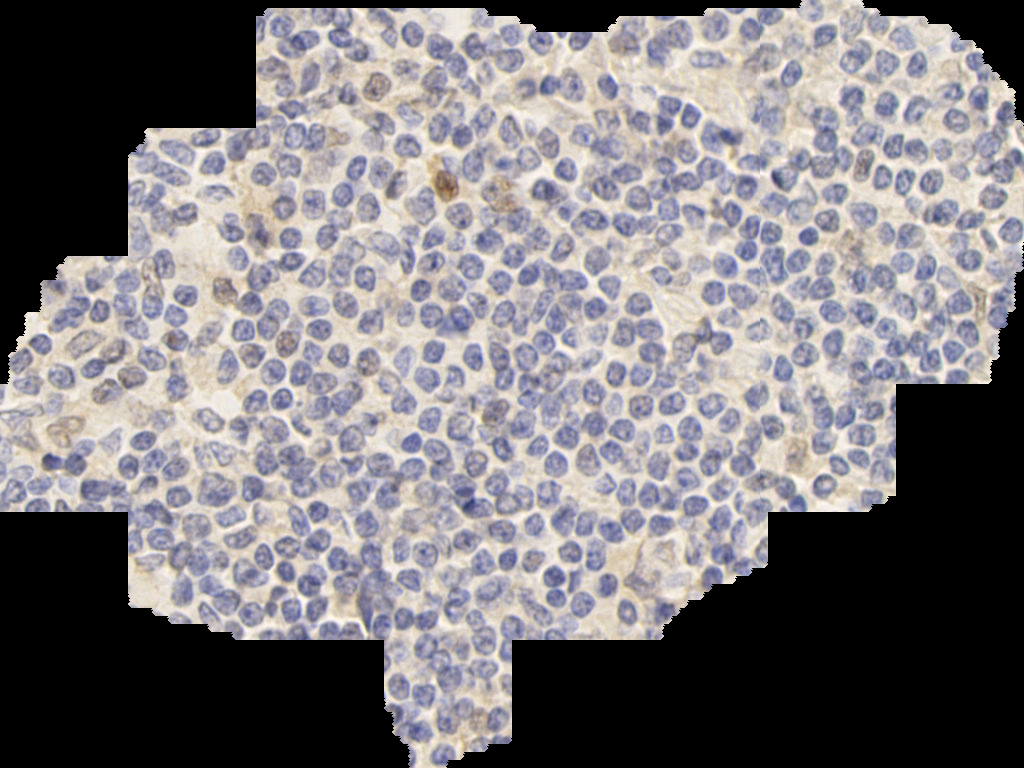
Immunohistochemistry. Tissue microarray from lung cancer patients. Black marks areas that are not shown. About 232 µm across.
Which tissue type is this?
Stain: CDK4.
Immune cells.